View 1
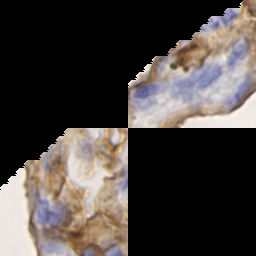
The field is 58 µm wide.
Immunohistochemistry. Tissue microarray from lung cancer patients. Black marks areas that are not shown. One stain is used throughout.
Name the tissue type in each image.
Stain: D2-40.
Alveoli.
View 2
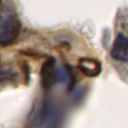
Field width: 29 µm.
Alveoli.